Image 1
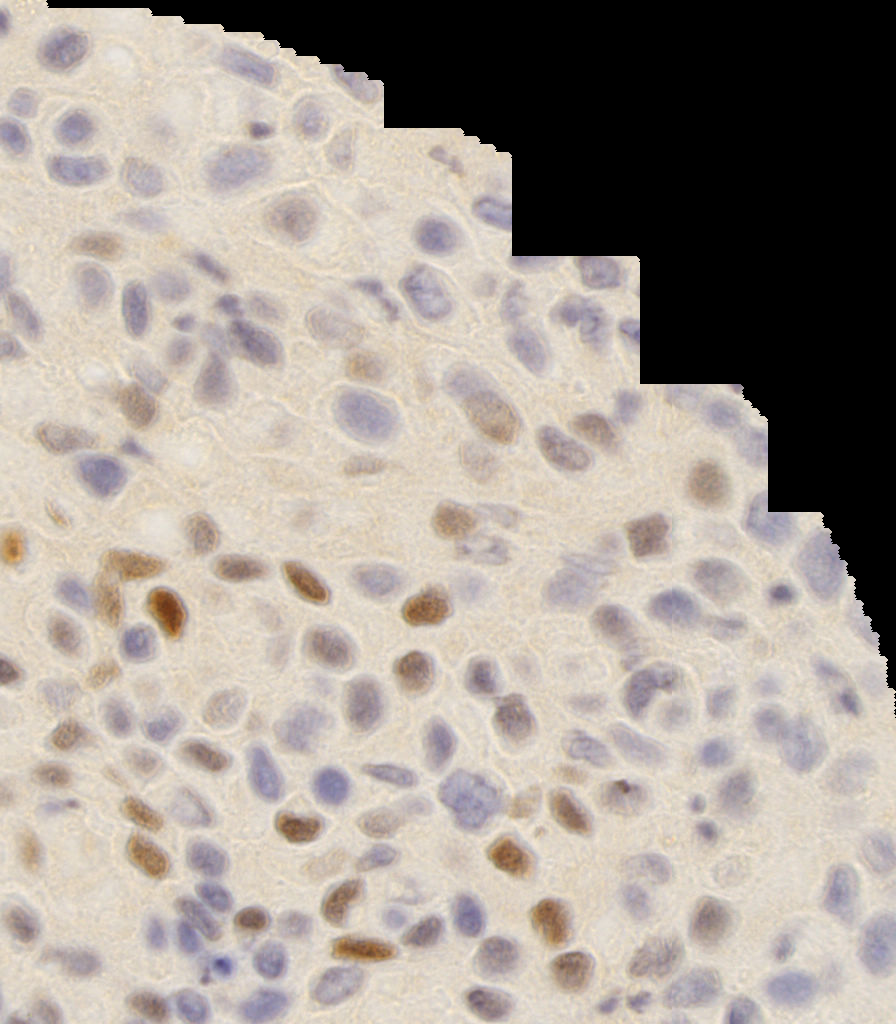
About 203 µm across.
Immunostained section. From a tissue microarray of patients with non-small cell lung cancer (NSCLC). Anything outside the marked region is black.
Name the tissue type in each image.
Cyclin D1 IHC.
Tumor cells.
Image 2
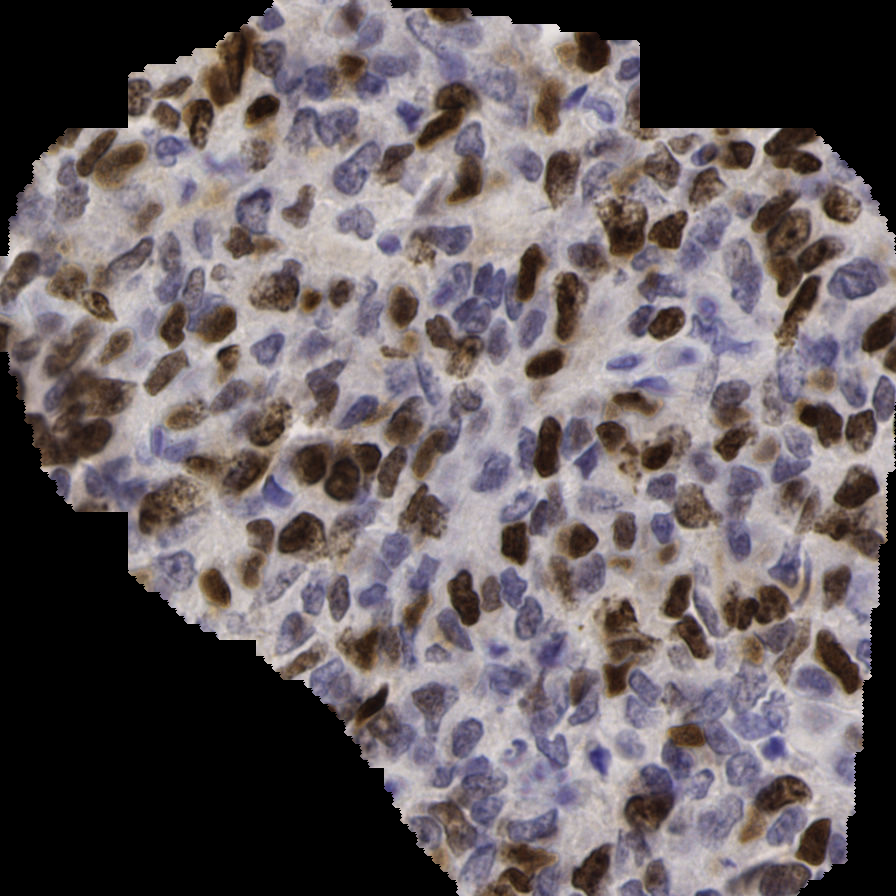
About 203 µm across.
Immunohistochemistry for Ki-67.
Tumor cells.
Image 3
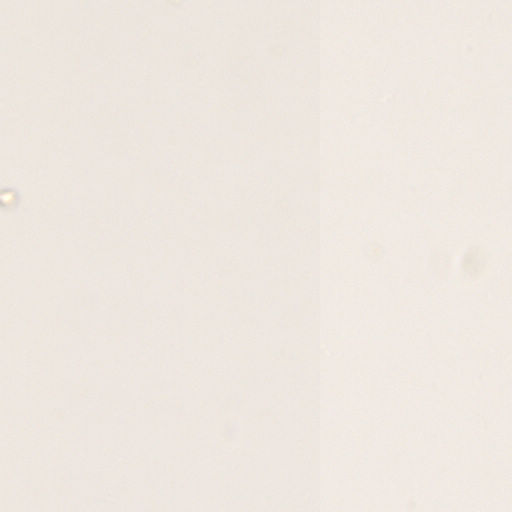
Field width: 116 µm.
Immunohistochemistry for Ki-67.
Background.
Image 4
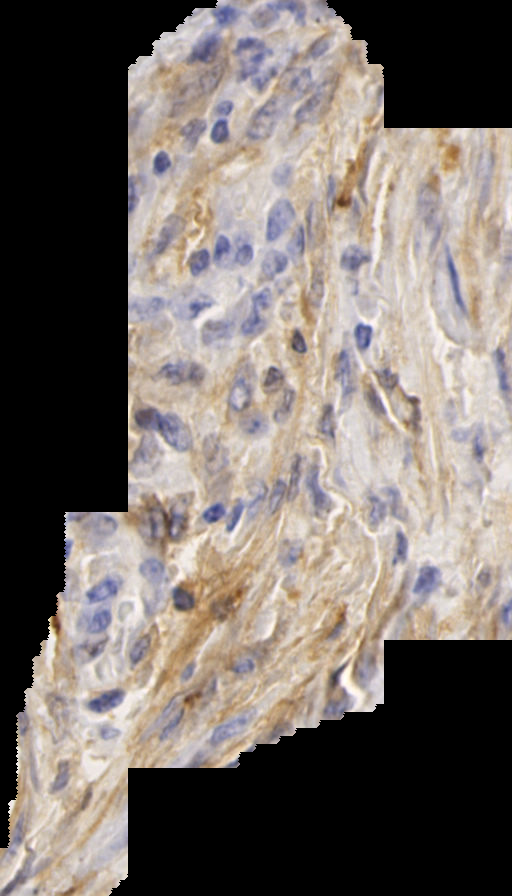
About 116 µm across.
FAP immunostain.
Stroma.